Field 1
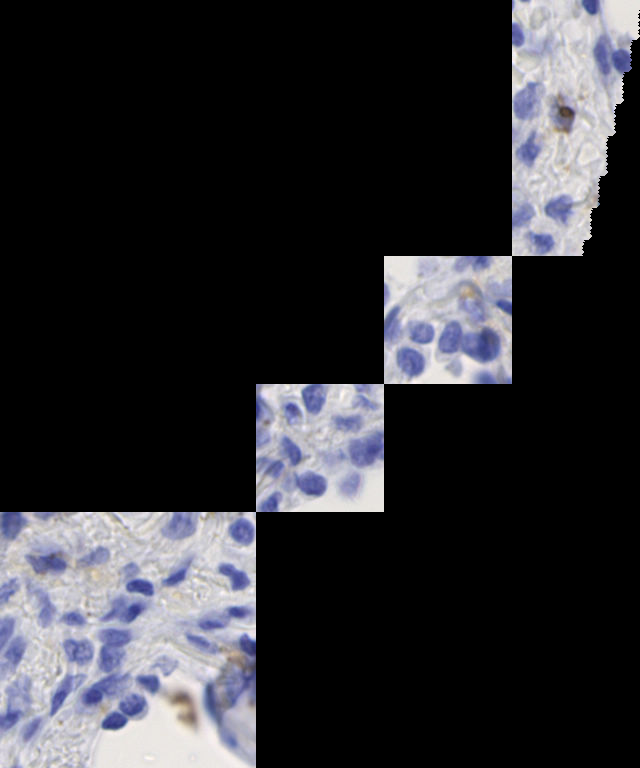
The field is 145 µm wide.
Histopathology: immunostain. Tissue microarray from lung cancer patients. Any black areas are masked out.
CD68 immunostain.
{"tissue": "alveoli"}
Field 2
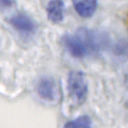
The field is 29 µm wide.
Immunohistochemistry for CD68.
{"tissue": "alveoli"}